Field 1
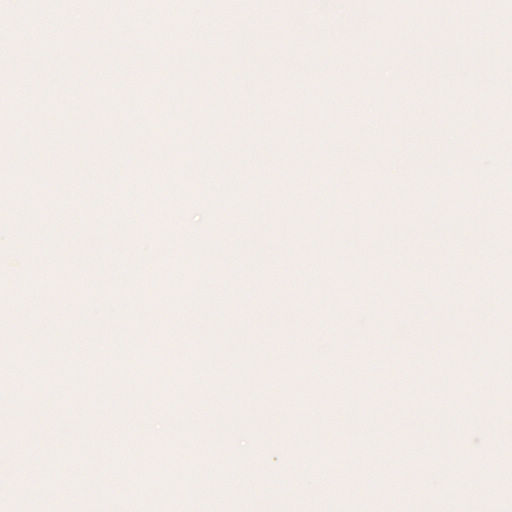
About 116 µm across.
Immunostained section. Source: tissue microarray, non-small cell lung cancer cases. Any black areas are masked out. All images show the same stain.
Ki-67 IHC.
Background.
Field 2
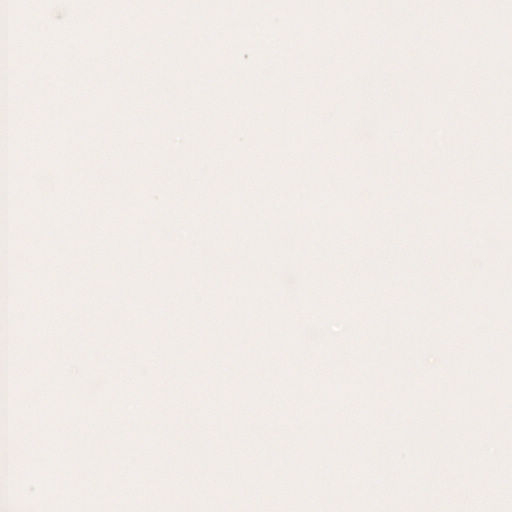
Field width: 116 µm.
Labeled "background".